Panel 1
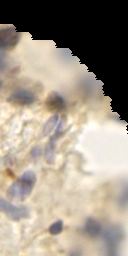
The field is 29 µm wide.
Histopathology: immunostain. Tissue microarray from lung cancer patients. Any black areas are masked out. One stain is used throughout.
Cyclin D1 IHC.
{"tissue": "alveoli"}
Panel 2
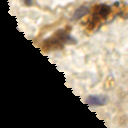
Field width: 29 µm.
{"tissue": "alveoli"}
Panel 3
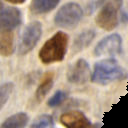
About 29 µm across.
{"tissue": "tumor"}